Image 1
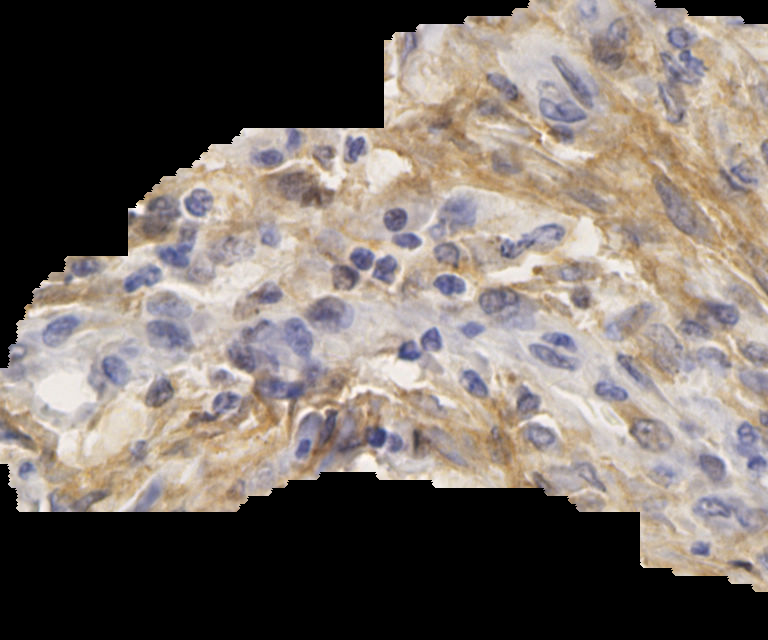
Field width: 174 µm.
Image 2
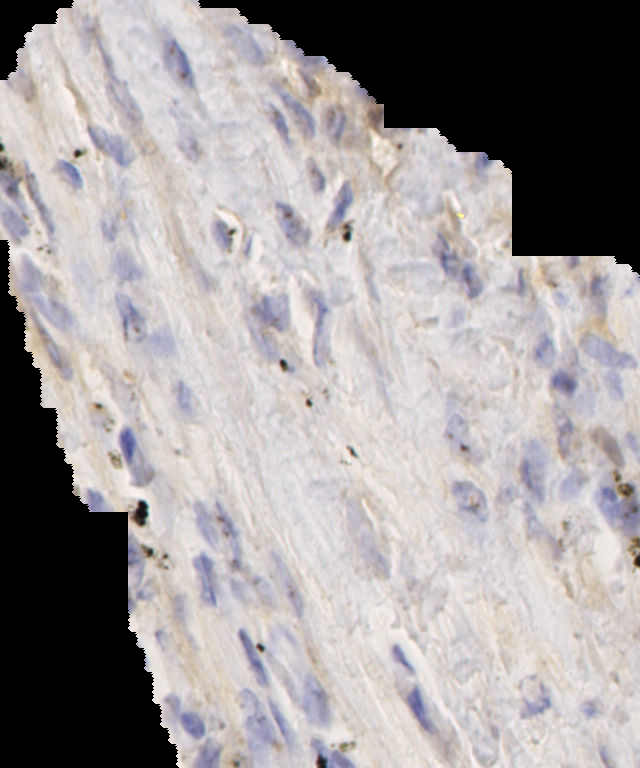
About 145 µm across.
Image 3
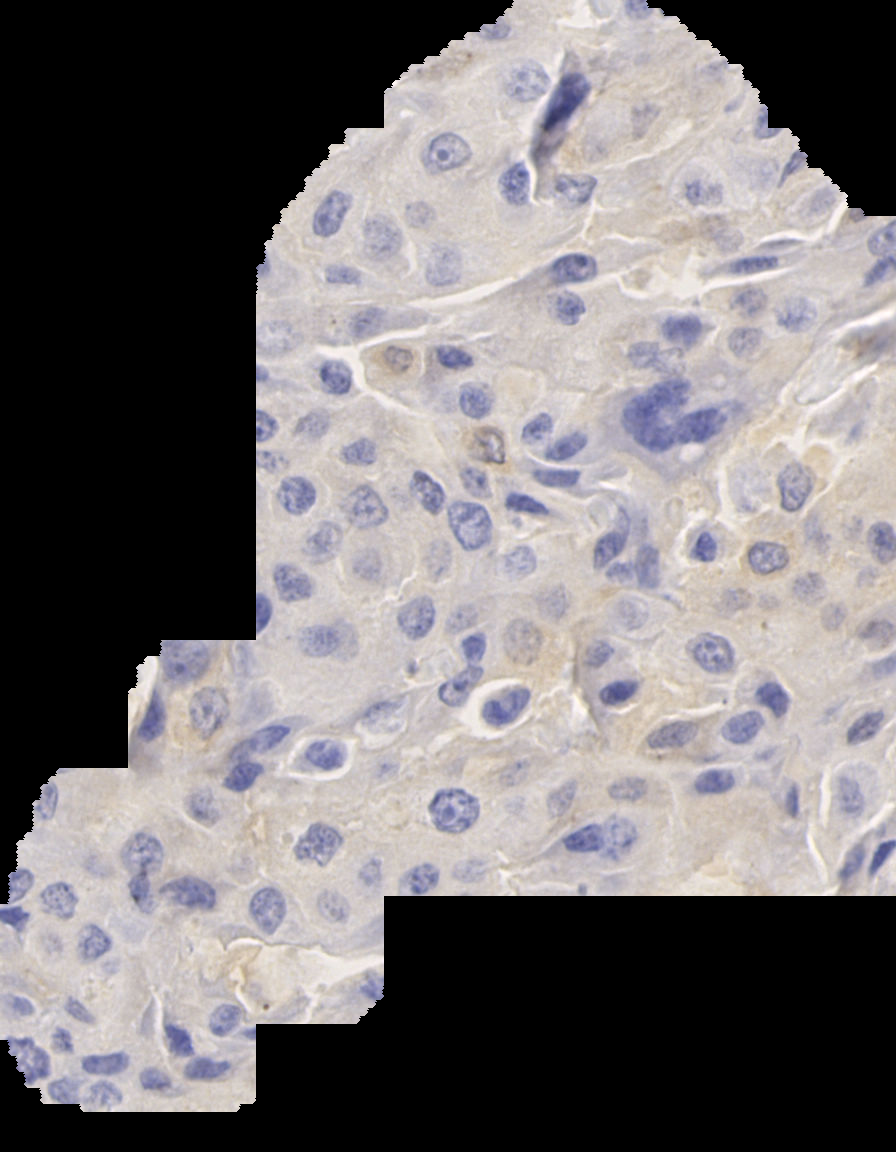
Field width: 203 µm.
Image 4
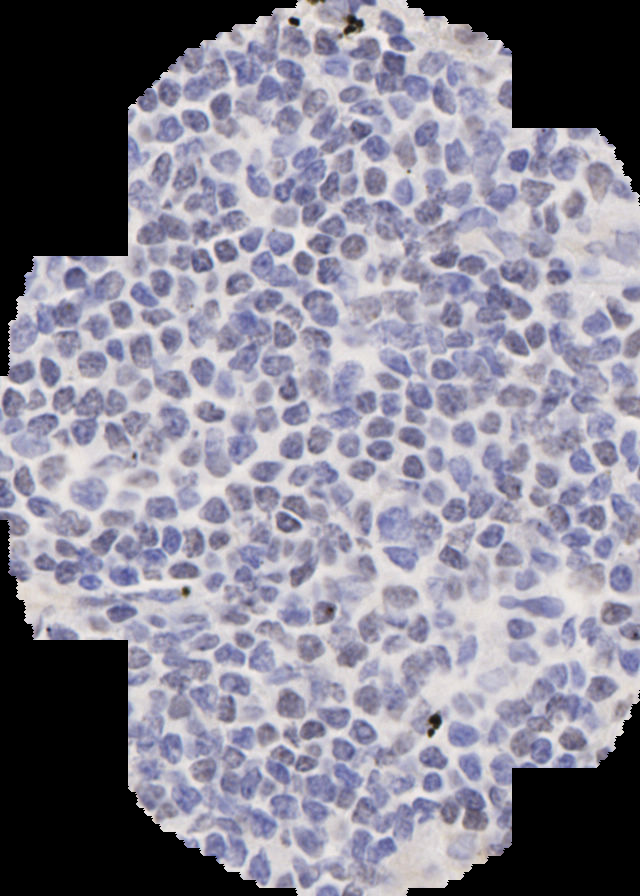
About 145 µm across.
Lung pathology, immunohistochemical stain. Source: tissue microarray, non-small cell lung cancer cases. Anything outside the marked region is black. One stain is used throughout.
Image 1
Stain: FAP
Tissue: stroma
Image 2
Tissue: stroma
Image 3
Tissue: tumor
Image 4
Tissue: immune cells